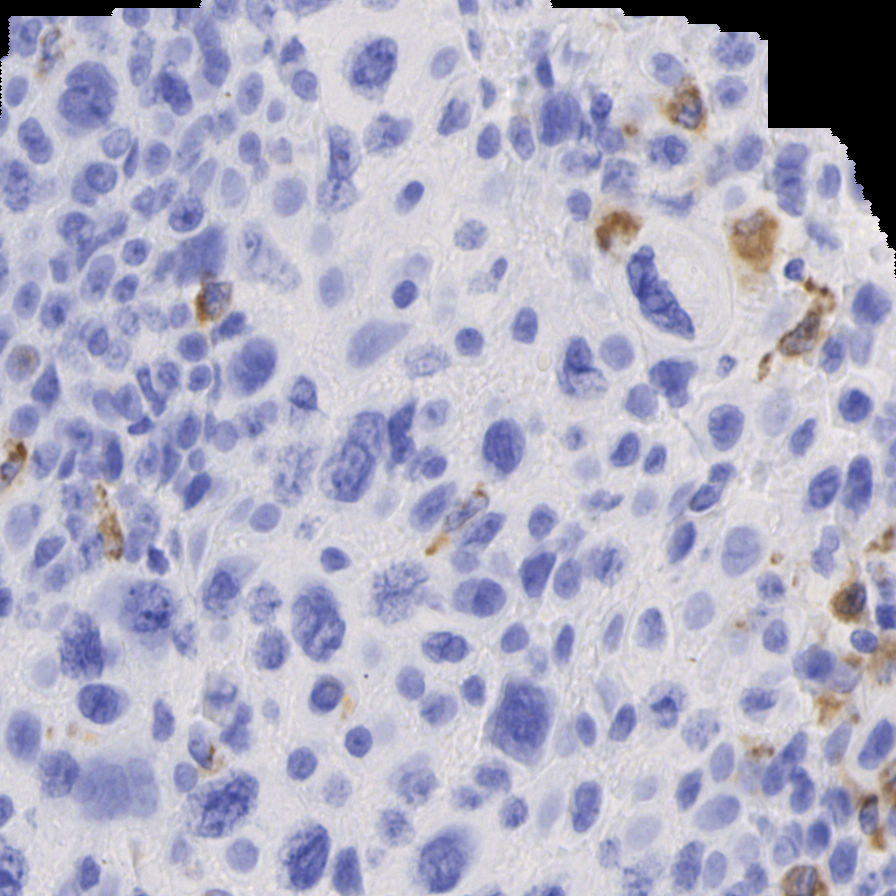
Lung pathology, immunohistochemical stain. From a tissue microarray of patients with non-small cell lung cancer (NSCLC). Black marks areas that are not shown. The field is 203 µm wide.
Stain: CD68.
This field shows tumor.